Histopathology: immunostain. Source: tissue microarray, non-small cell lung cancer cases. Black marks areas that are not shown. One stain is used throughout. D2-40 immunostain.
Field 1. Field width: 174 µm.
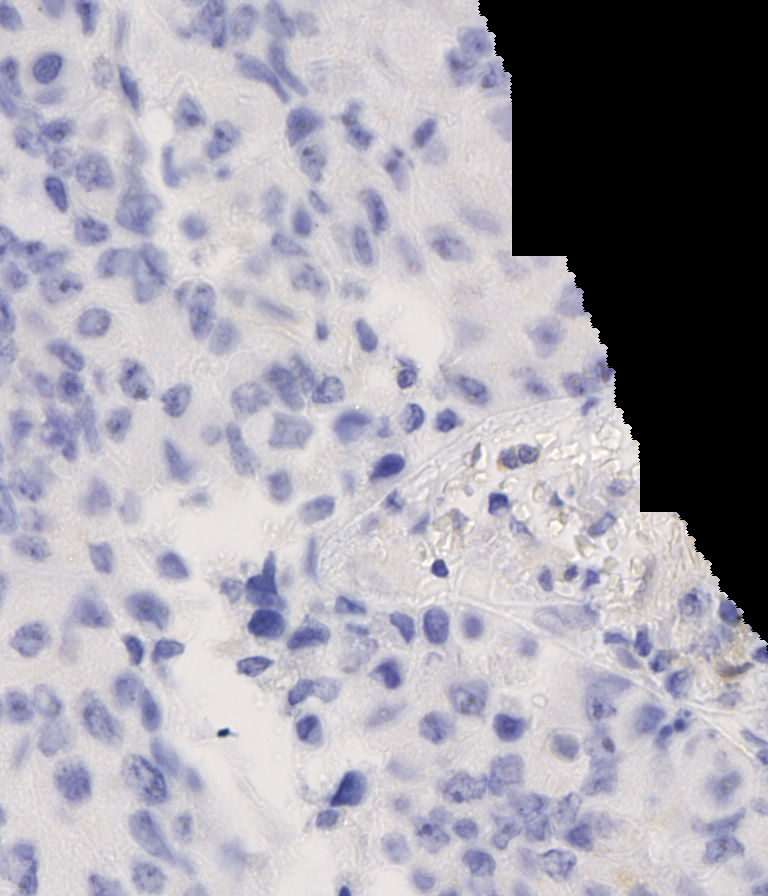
Tissue: tumor
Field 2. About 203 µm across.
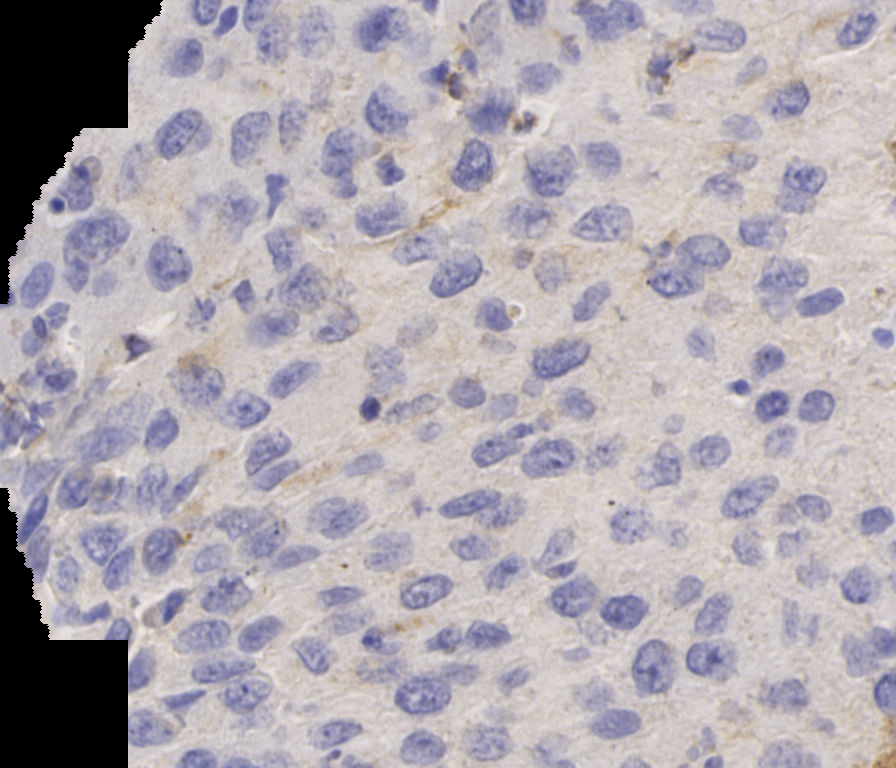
Tissue: tumor
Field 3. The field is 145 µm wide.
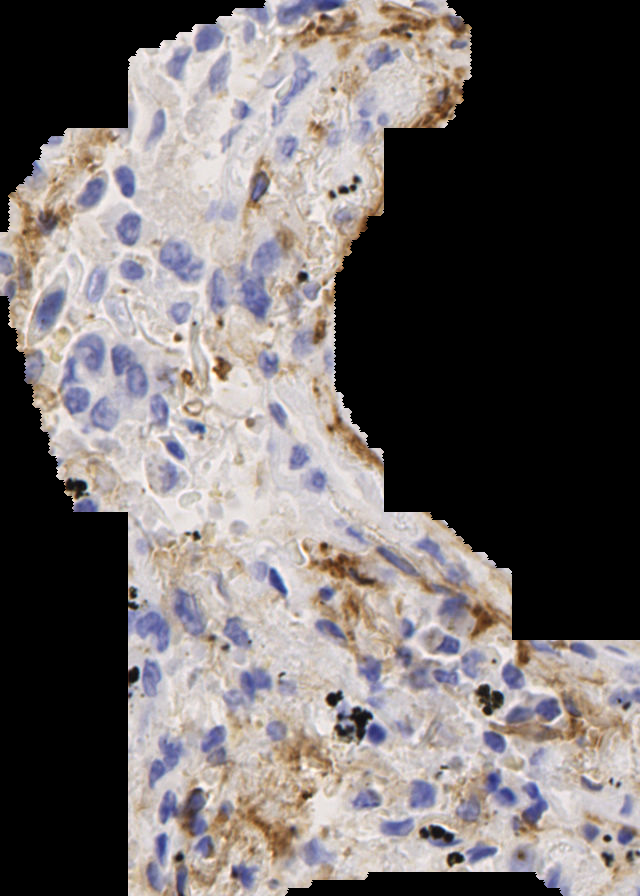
Tissue: stroma